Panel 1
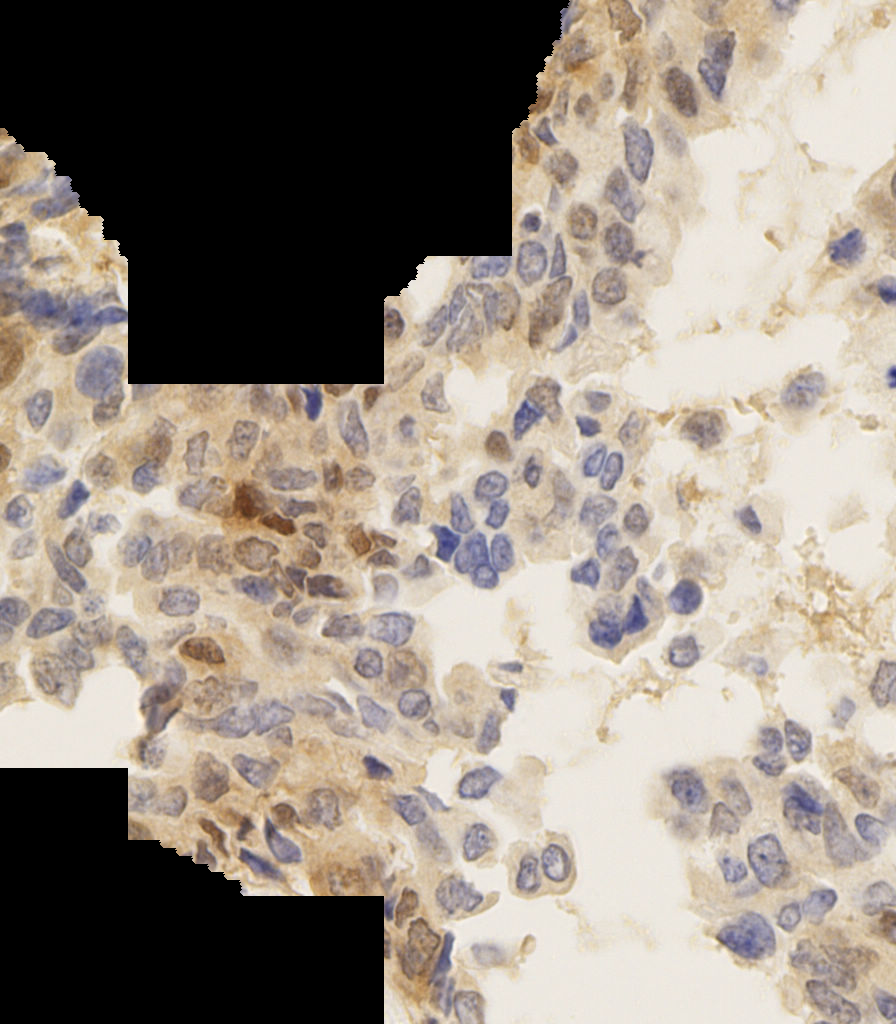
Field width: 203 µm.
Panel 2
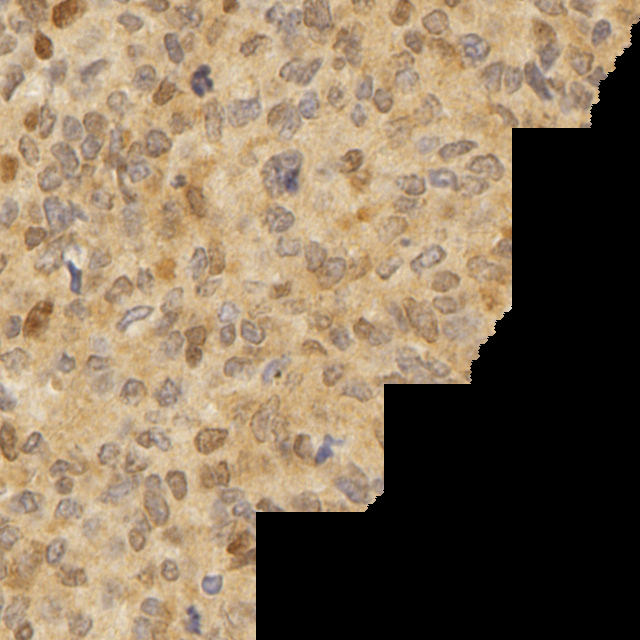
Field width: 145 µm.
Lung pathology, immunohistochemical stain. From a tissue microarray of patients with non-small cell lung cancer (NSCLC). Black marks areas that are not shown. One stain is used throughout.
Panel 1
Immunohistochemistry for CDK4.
This field shows tumor tissue.
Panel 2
Tissue type: tumor tissue.